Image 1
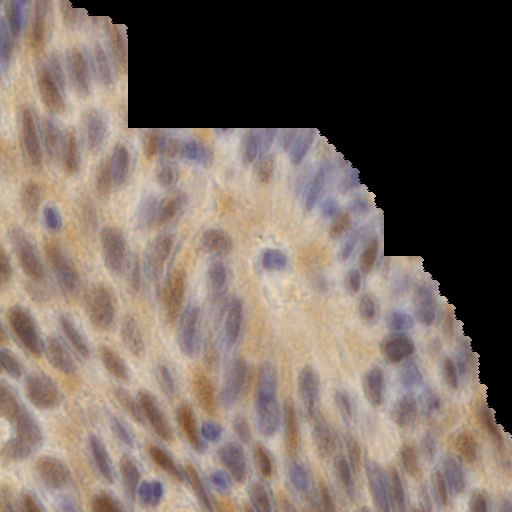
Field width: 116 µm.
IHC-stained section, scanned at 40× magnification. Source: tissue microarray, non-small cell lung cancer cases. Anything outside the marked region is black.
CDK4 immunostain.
Tumor cells.
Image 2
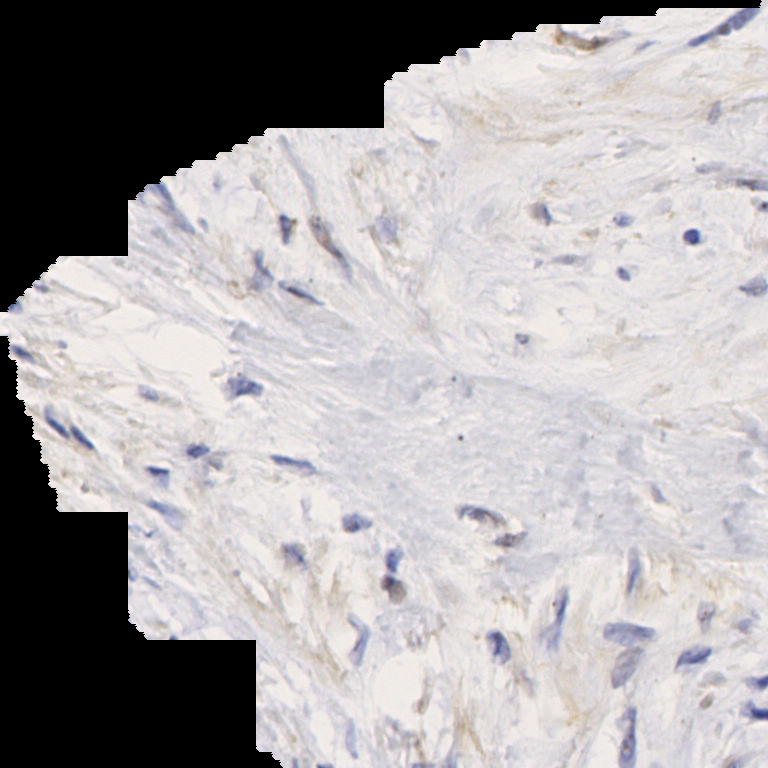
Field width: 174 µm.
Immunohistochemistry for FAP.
Stromal tissue.
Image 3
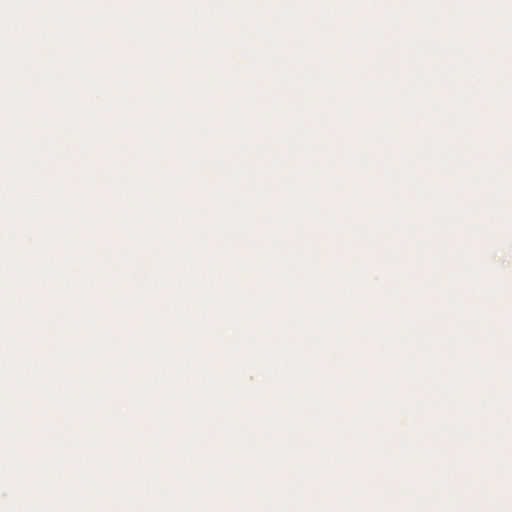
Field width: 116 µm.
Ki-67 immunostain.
Labeled "background".
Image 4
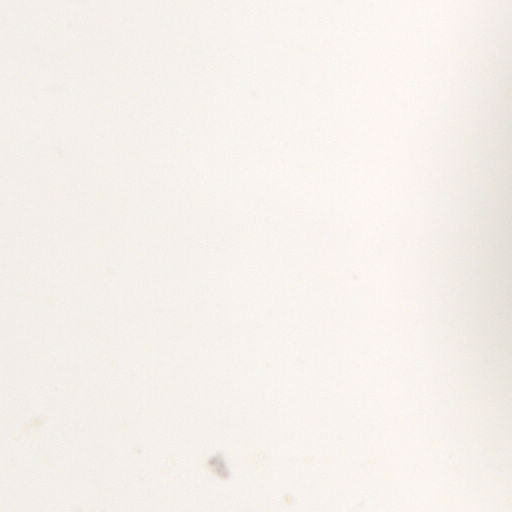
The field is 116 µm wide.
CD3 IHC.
Background.